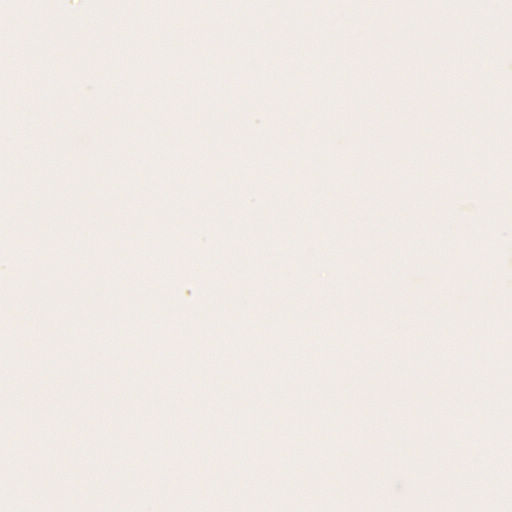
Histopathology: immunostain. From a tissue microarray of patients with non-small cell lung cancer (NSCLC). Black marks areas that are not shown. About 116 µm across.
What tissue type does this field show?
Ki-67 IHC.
Background.